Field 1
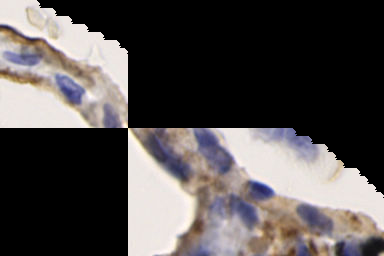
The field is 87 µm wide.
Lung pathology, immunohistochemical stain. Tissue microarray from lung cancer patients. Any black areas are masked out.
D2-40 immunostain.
The region was marked as alveolar tissue.
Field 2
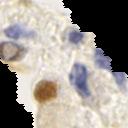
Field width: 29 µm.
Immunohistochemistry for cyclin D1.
Tissue type: alveolar tissue.